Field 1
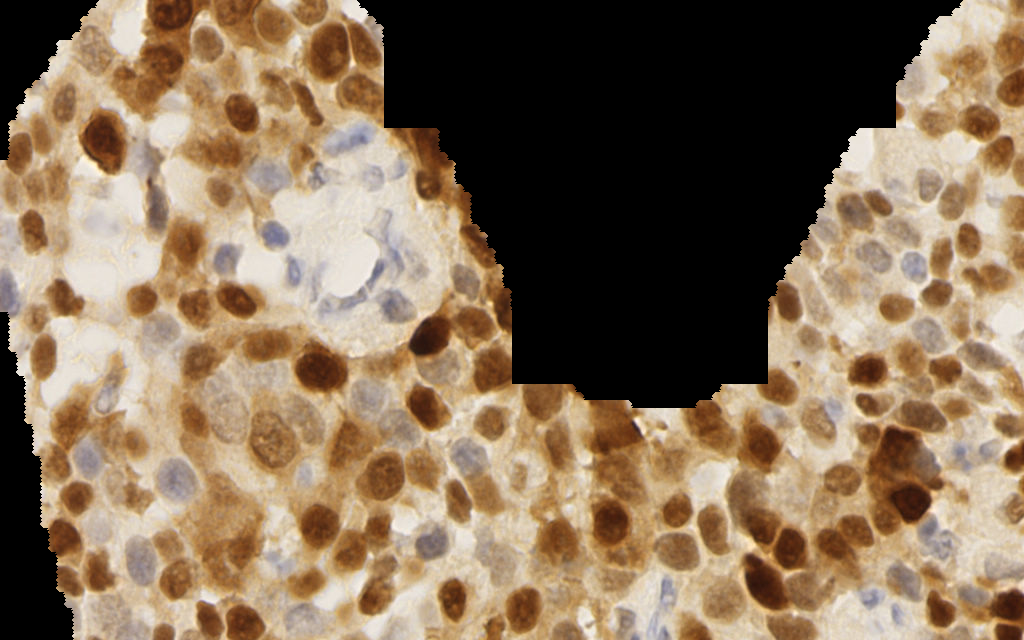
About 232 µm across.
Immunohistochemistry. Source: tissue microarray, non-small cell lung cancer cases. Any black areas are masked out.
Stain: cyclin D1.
Tissue type: tumor.
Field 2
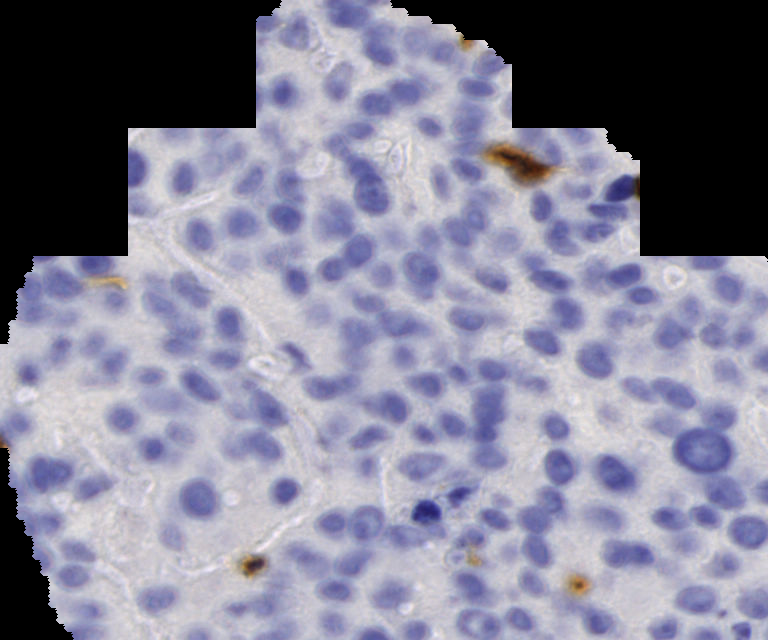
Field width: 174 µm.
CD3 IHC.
Tissue type: tumor.
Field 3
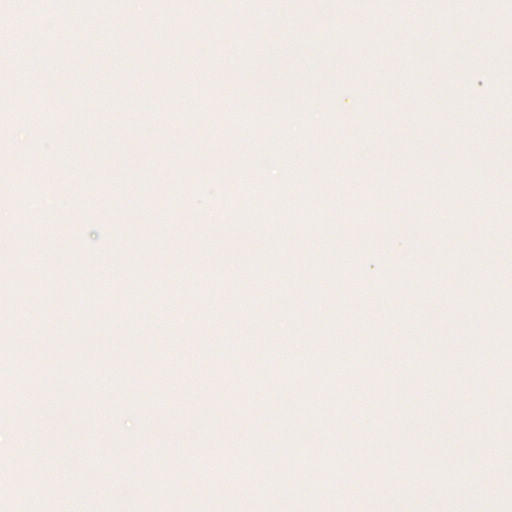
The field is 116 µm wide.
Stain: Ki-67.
Background.
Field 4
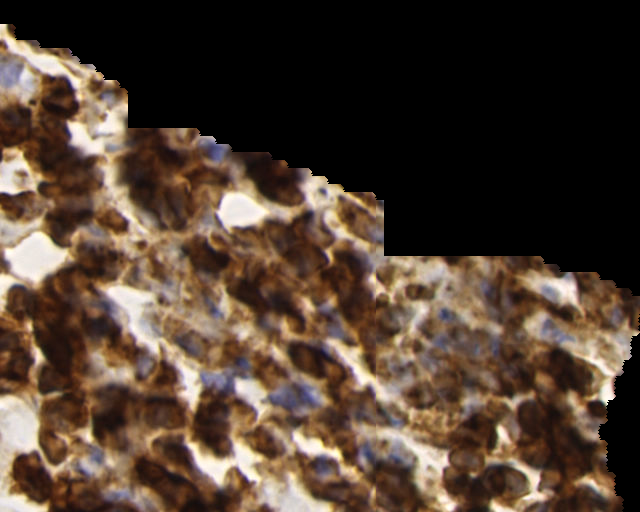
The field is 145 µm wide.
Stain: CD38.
This field shows immune cells.
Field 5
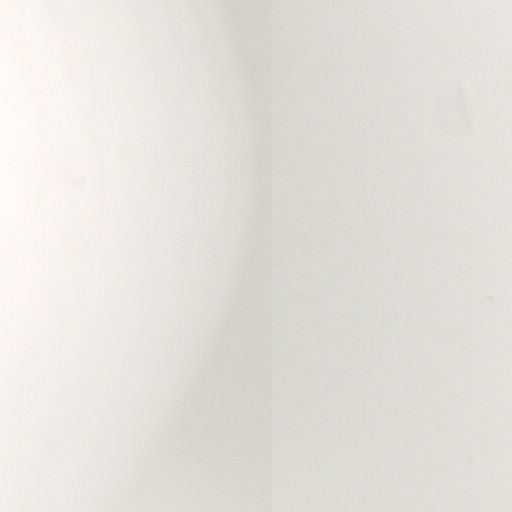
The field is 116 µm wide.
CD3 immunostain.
Labeled "background".
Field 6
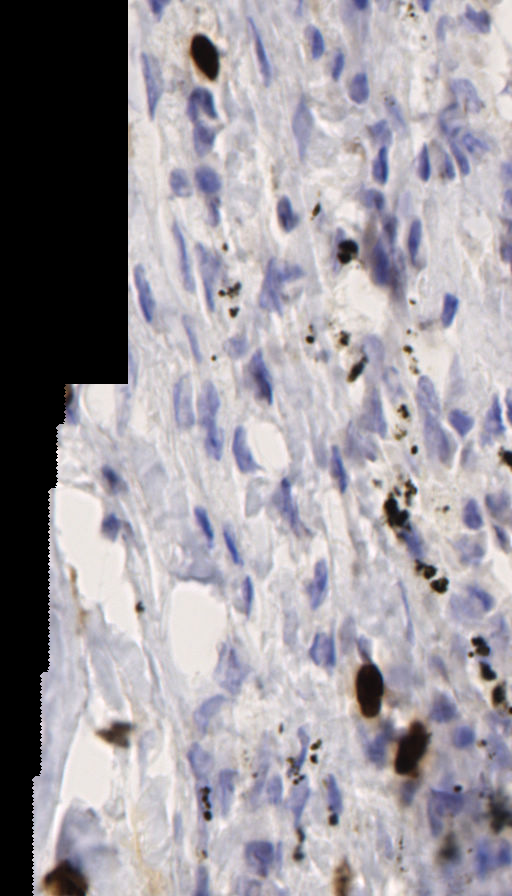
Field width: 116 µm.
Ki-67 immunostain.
Stromal tissue.